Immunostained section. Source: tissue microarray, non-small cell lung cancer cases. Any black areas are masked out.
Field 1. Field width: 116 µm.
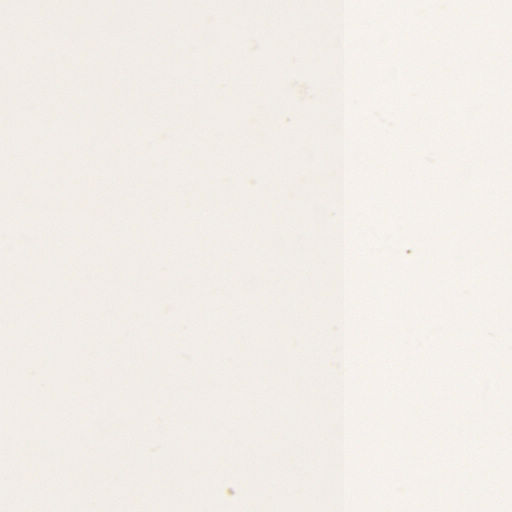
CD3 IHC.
{"tissue": "background"}
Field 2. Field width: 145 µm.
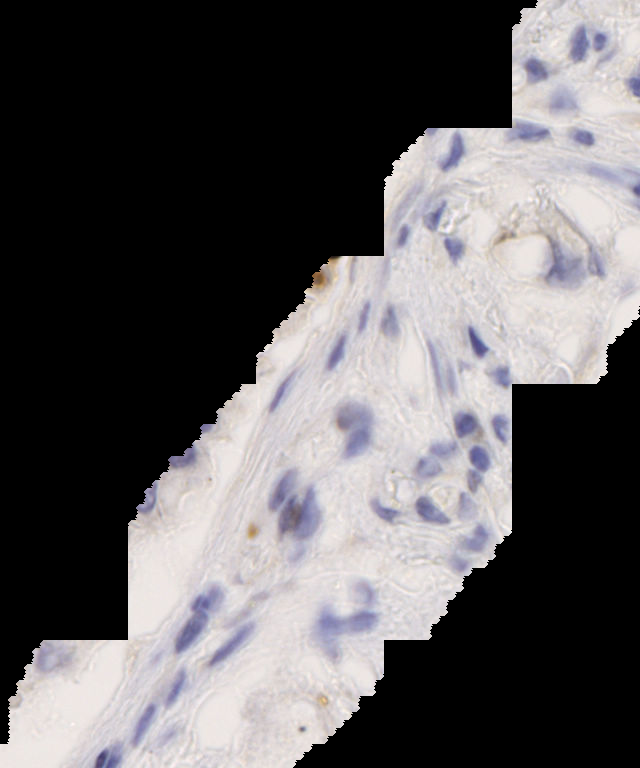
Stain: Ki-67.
{"tissue": "stroma"}